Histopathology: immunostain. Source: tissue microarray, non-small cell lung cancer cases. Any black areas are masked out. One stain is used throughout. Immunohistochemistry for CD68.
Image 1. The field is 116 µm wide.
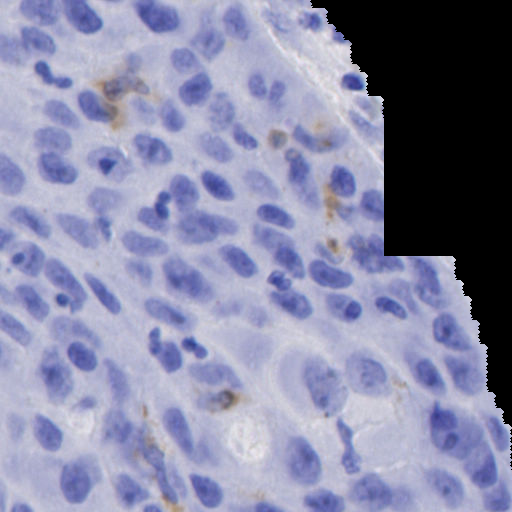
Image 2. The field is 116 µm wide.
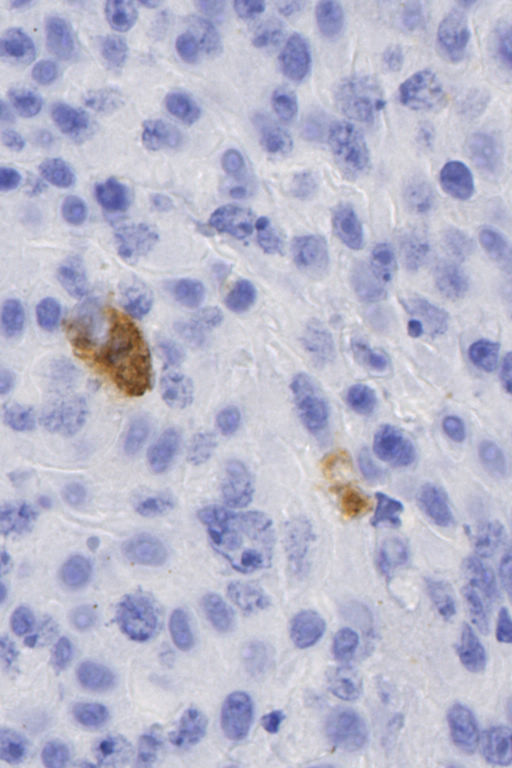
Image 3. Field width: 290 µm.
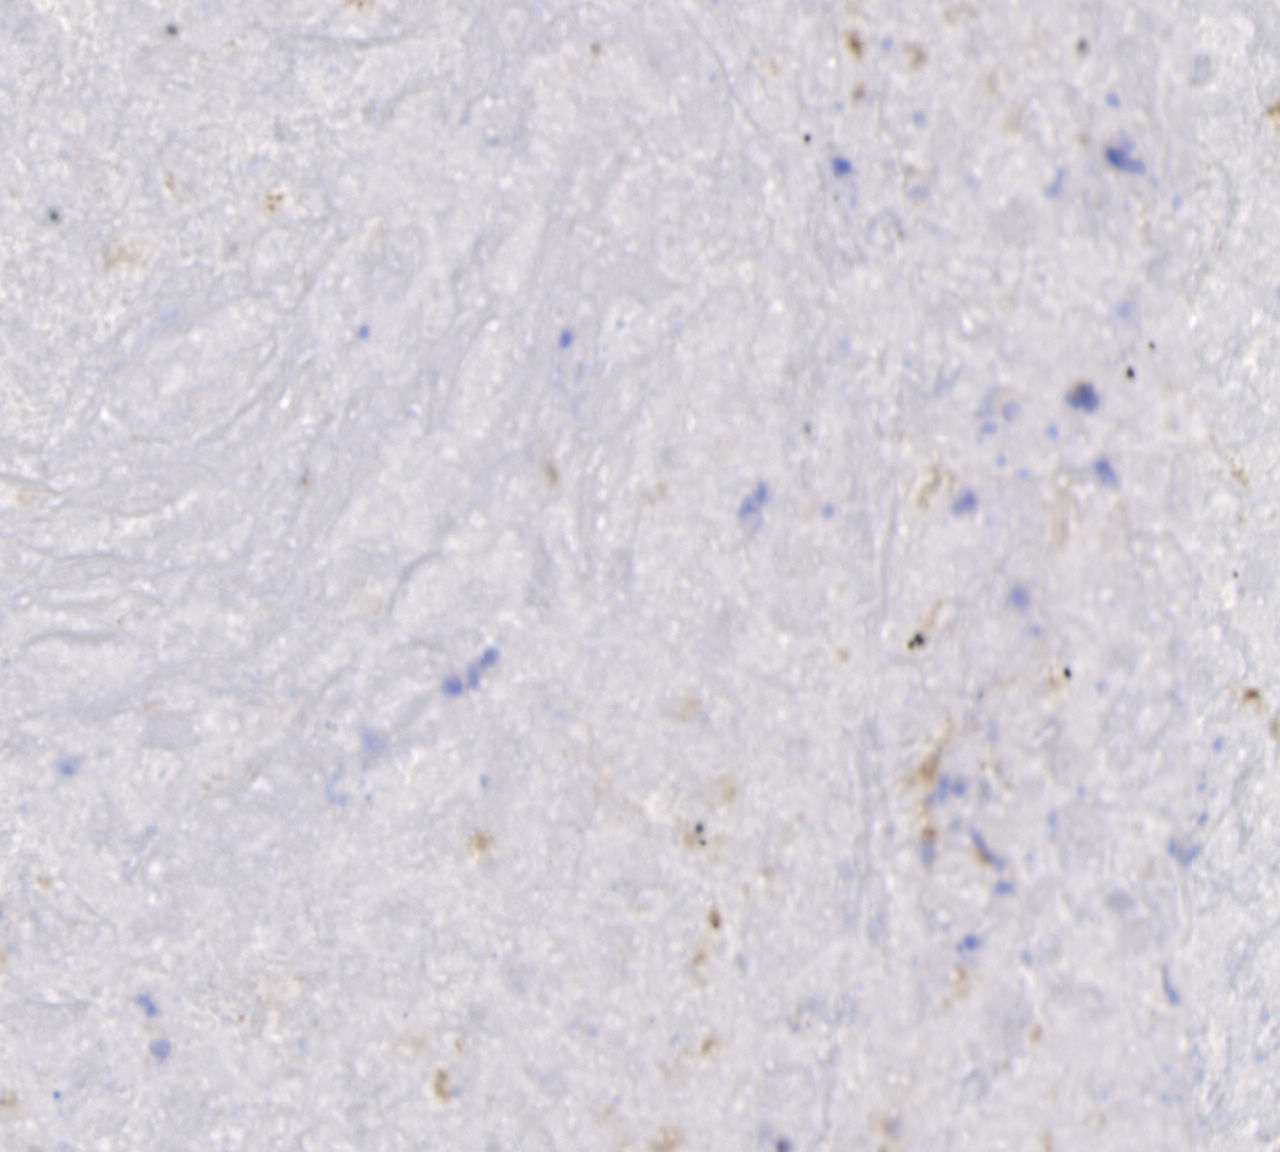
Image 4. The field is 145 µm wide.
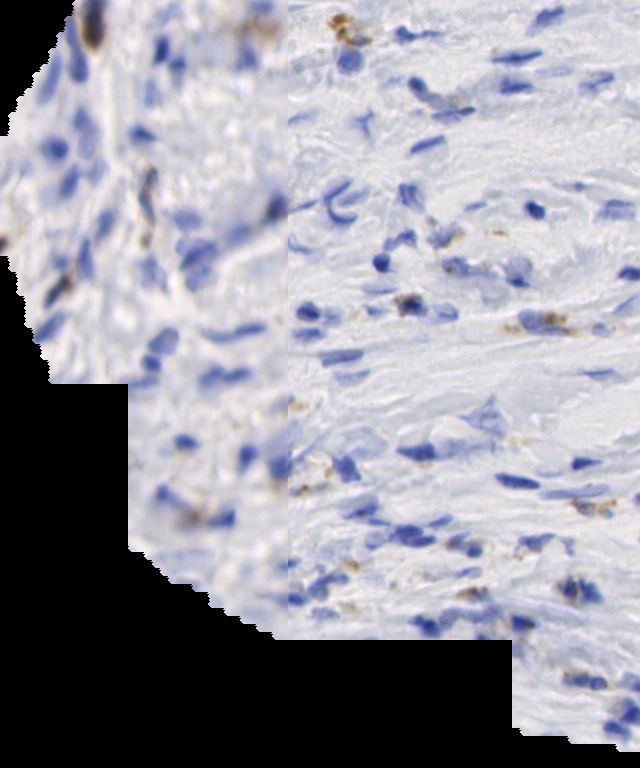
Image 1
{"tissue": "tumor"}
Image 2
{"tissue": "tumor"}
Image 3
{"tissue": "necrosis"}
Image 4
{"tissue": "stroma"}